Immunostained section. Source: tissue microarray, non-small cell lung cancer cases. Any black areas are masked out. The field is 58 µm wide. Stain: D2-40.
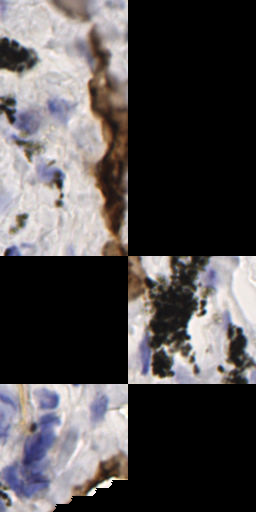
Tissue: alveoli